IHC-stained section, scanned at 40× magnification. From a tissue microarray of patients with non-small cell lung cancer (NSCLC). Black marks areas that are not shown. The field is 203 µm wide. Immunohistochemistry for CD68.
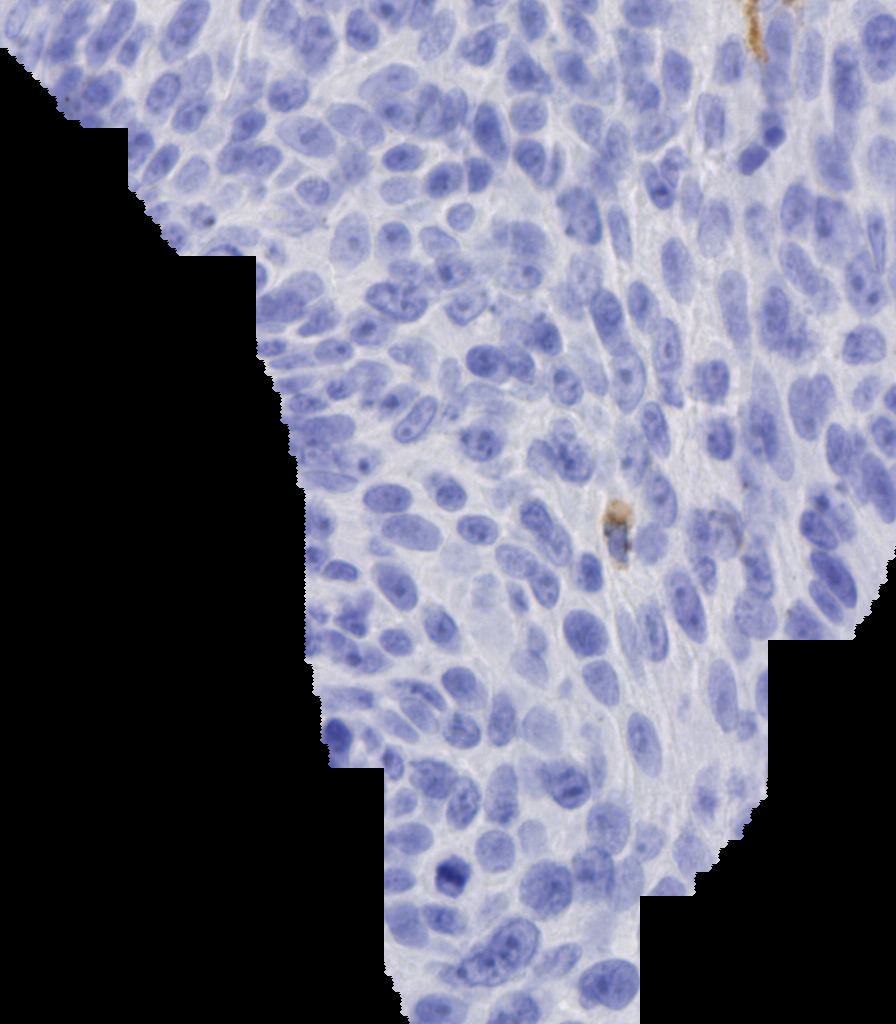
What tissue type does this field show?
Tumor cells.